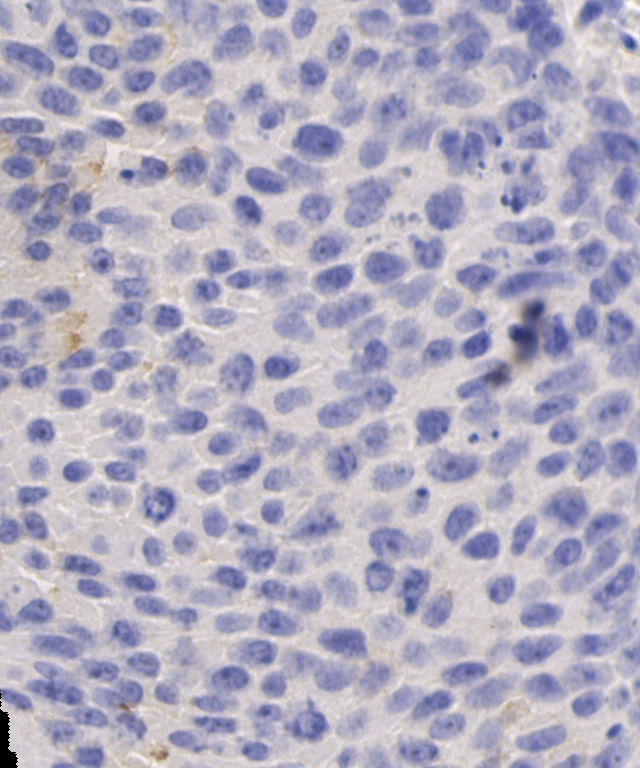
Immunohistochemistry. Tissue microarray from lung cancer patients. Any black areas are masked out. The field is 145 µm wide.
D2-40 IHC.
Tissue type: tumor.